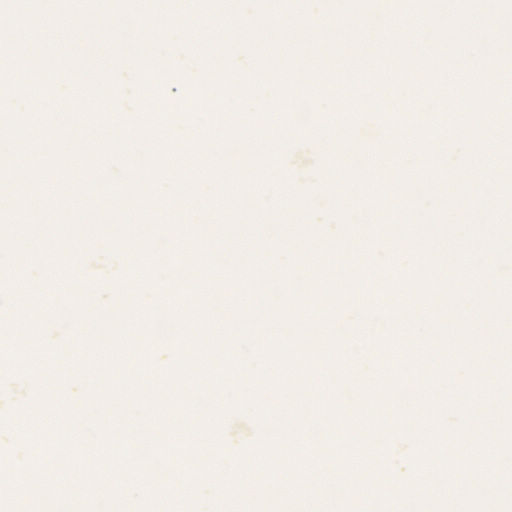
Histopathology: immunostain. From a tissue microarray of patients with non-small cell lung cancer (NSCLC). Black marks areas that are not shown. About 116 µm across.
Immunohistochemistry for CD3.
{"tissue": "background"}